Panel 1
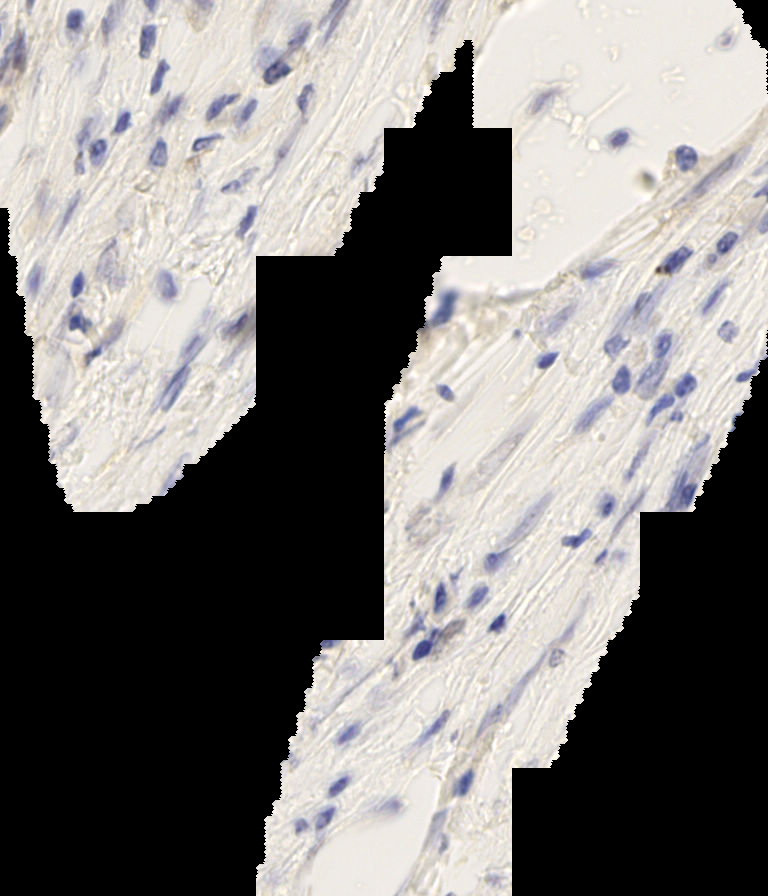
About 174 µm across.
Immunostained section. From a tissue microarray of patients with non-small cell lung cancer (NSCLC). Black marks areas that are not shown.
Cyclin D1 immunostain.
{"tissue": "stroma"}
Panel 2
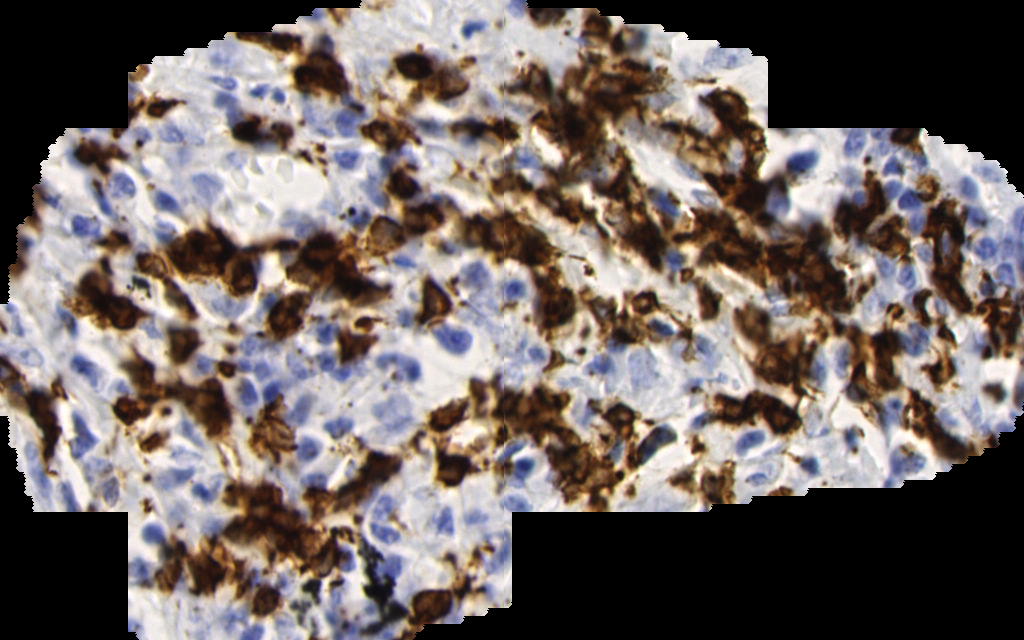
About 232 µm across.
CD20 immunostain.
{"tissue": "immune cells"}
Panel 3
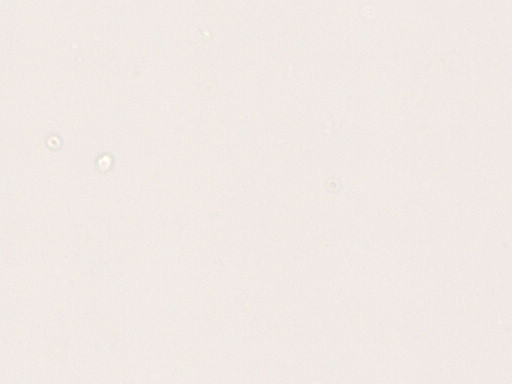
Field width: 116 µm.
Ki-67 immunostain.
{"tissue": "background"}
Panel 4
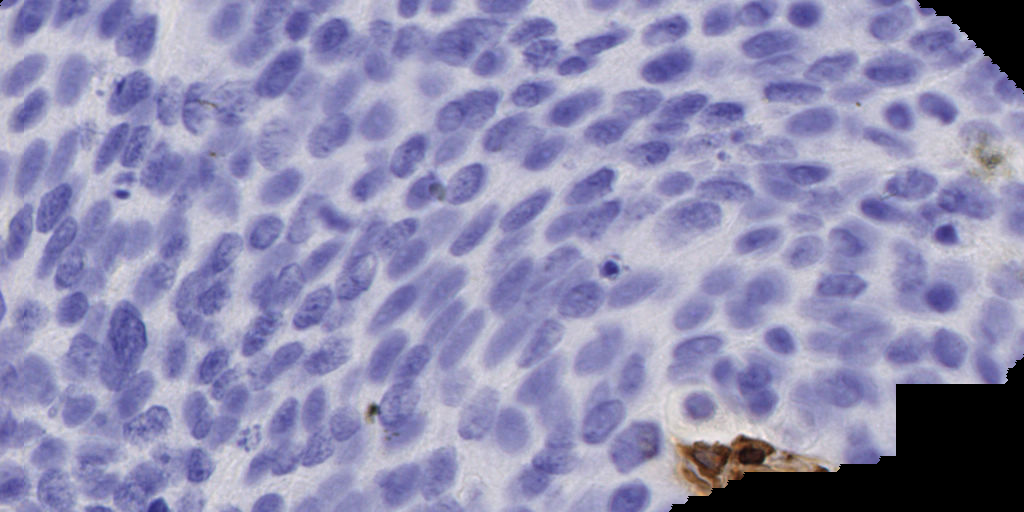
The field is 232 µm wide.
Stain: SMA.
{"tissue": "tumor"}